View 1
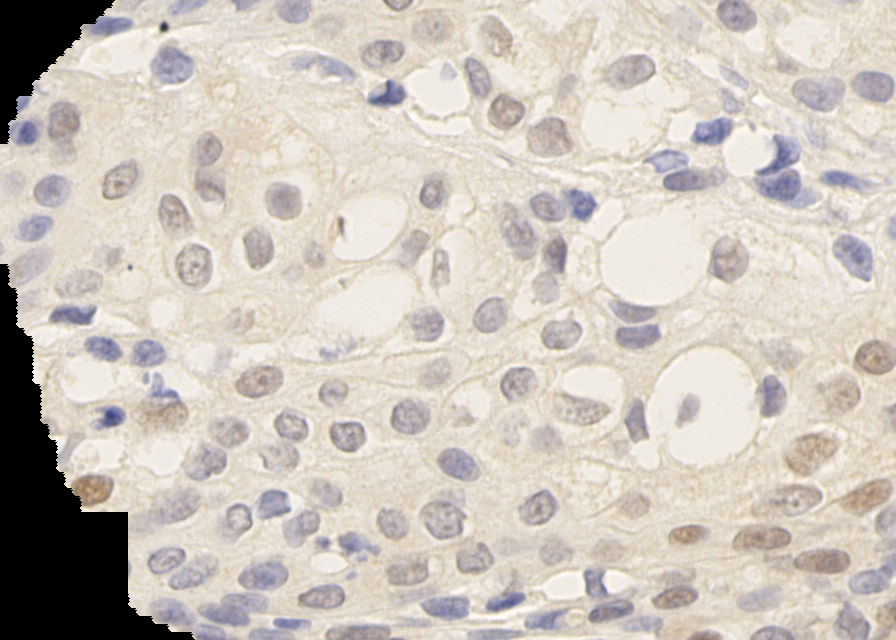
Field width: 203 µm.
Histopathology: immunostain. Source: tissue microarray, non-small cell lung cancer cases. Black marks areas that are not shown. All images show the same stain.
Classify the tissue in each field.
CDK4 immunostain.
Tumor tissue.
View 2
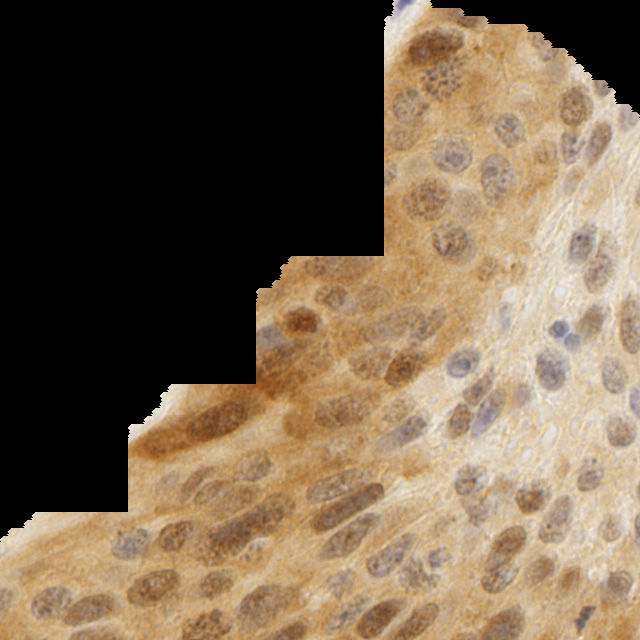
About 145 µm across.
Tumor tissue.
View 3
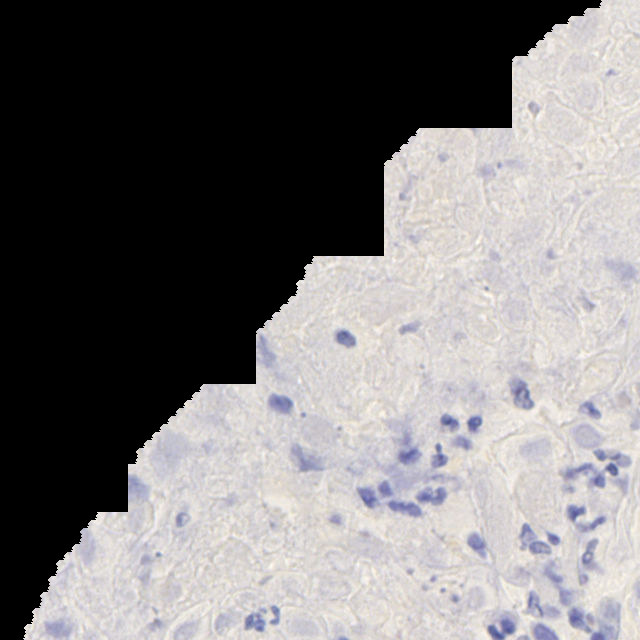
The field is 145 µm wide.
Necrosis.